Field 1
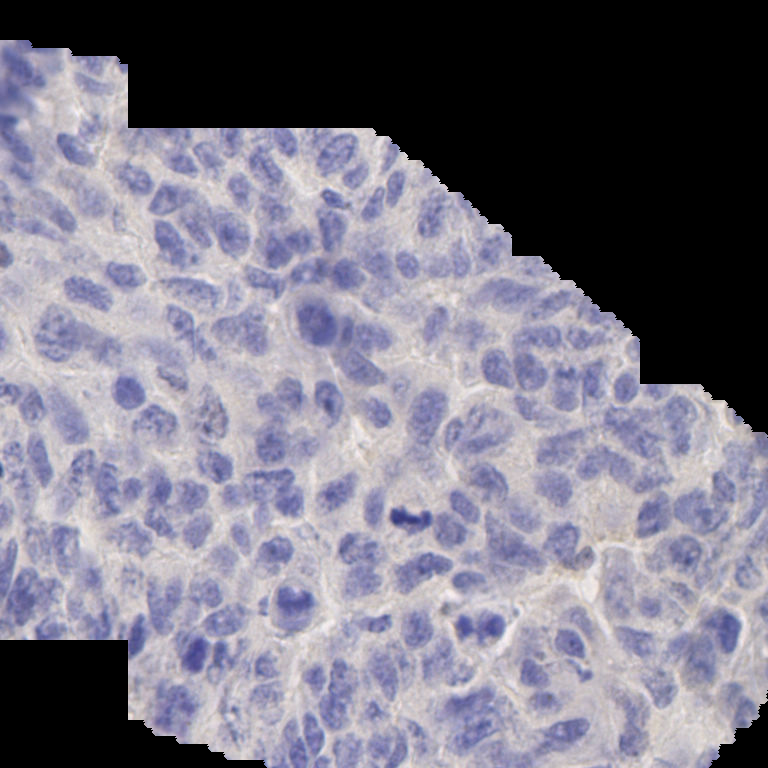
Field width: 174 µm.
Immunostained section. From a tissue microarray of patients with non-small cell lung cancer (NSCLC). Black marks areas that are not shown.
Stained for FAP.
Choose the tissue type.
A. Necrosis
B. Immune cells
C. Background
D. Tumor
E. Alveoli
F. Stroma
D. Tumor
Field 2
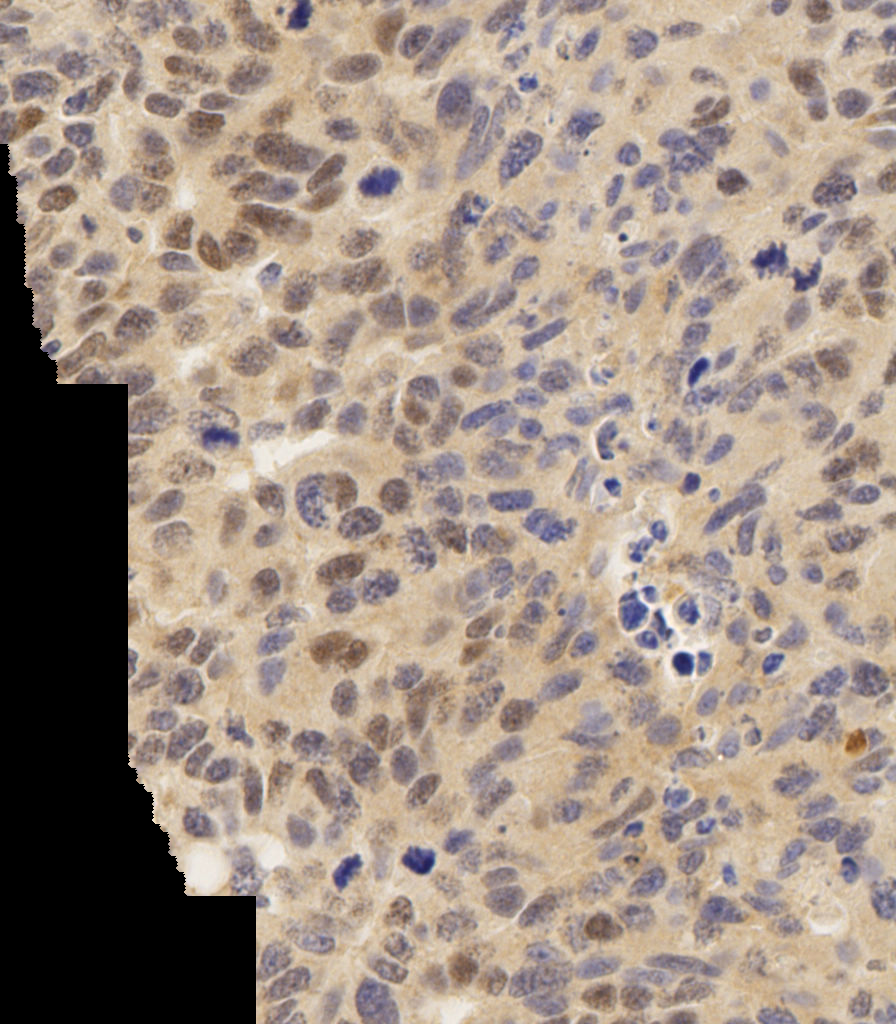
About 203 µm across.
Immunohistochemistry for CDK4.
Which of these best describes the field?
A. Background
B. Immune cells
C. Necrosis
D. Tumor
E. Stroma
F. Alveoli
D. Tumor